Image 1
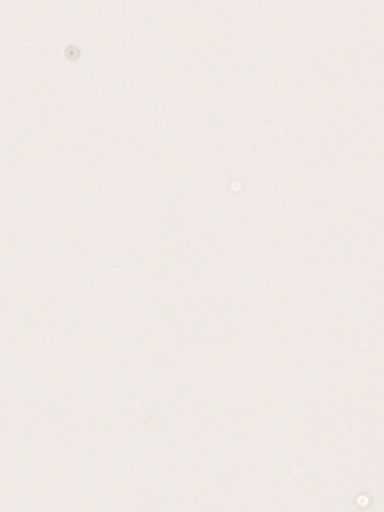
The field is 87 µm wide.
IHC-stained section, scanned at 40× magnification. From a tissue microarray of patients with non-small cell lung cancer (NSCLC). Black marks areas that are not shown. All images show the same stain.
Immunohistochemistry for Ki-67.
Tissue type: background.
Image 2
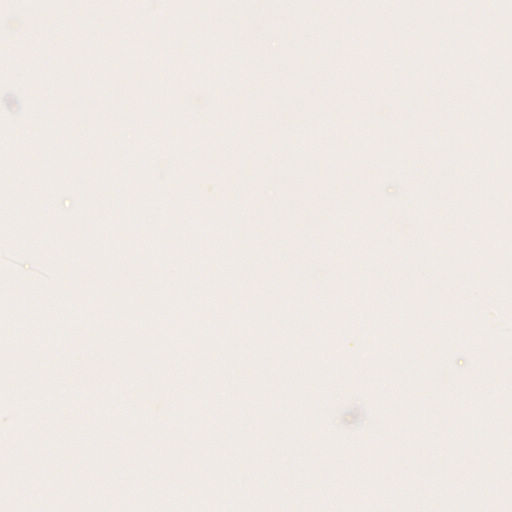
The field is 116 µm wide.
Labeled "background".
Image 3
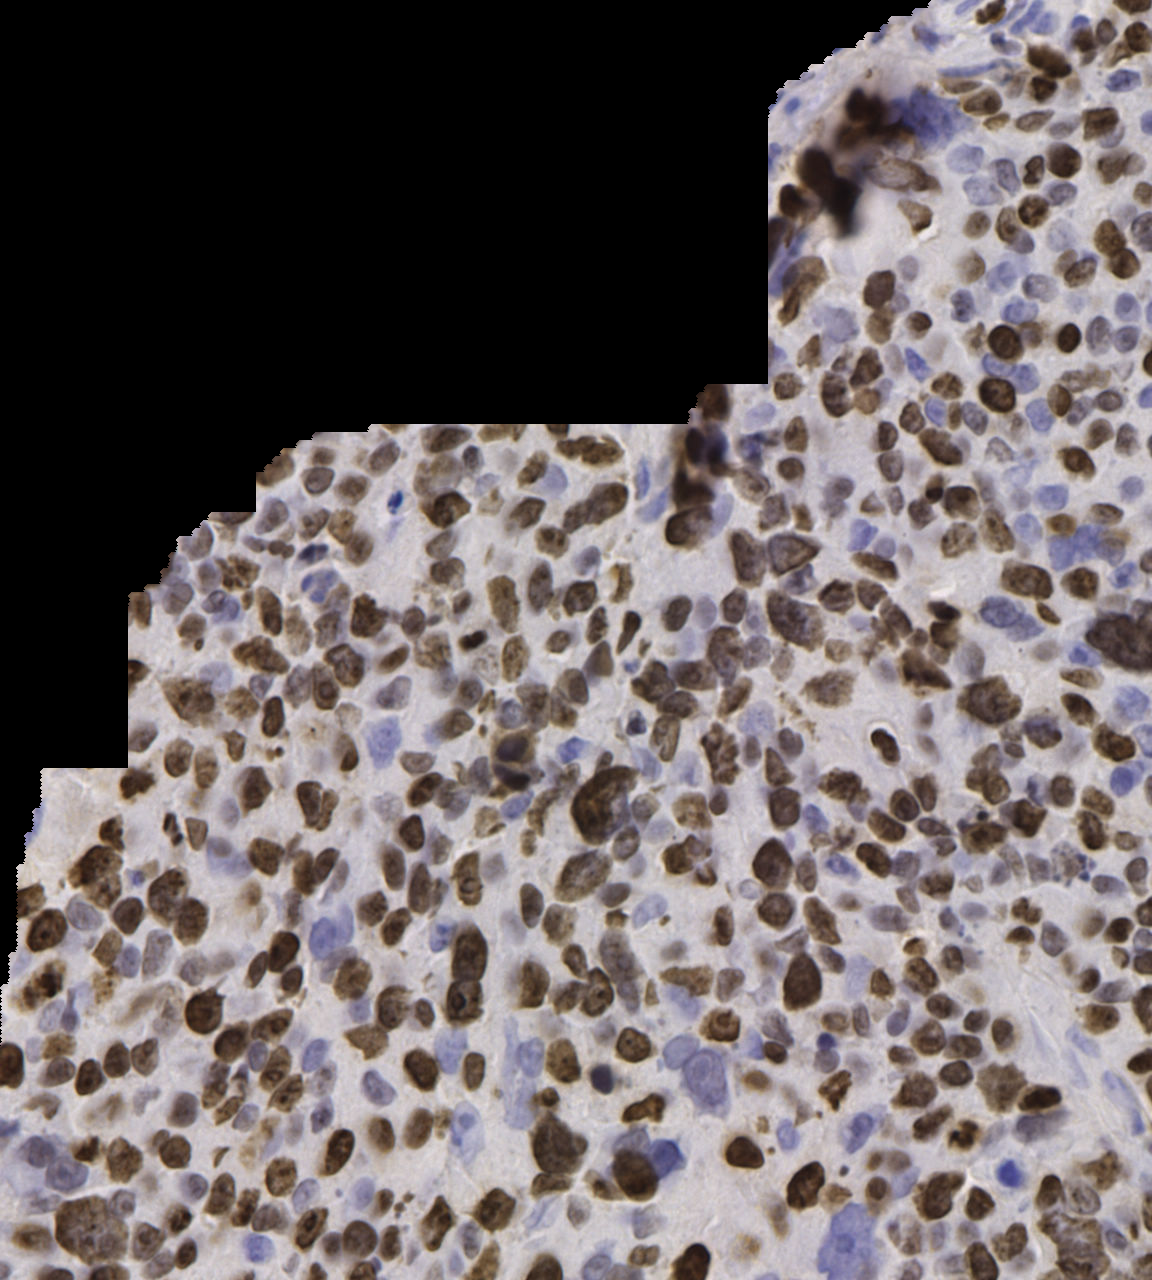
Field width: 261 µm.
Tissue type: tumor.
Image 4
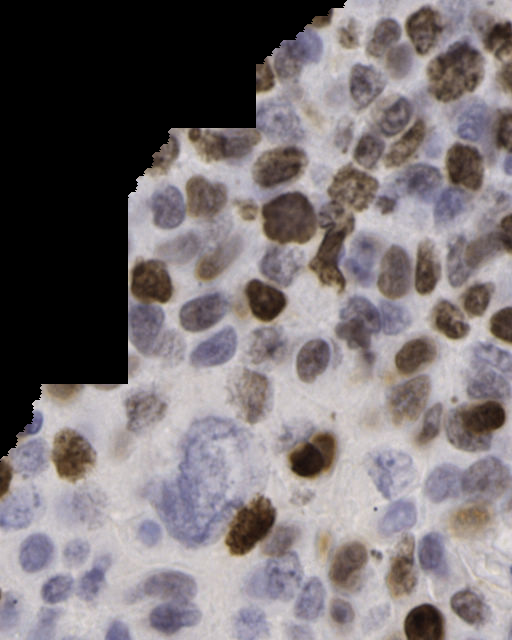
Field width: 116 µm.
Tissue type: tumor.